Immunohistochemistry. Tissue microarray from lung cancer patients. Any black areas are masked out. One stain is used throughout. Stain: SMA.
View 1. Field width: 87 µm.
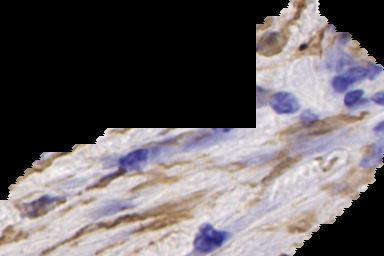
Tissue: stroma
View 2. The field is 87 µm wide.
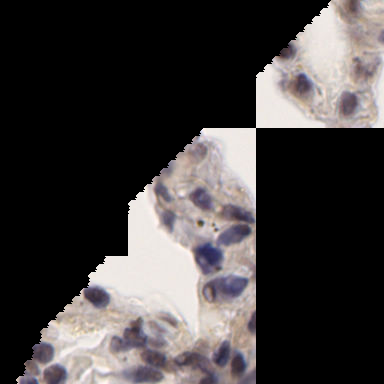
Tissue: alveoli
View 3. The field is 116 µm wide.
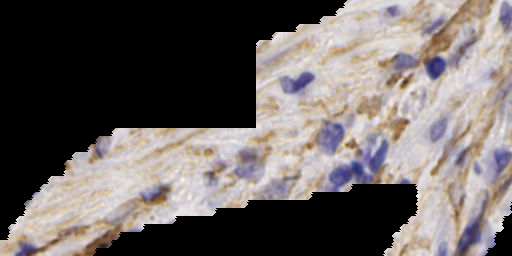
Tissue: stroma
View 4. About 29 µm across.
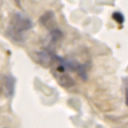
Tissue: alveoli
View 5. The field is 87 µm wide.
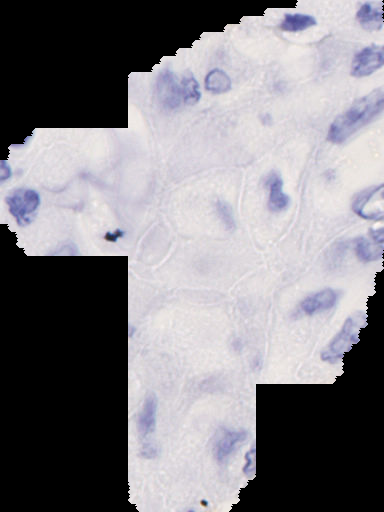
Tissue: tumor
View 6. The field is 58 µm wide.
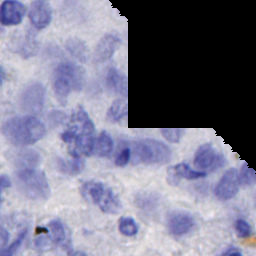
Tissue: tumor